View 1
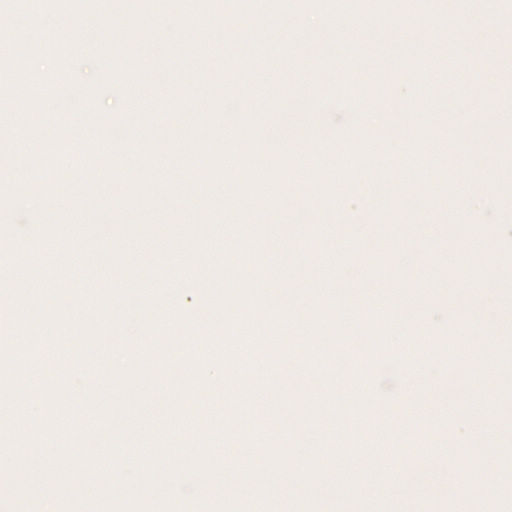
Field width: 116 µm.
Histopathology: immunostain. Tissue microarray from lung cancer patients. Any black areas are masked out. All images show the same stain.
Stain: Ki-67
Tissue: background
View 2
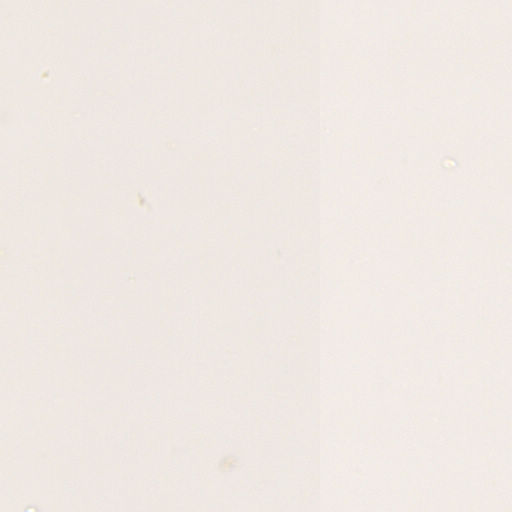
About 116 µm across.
Tissue: background
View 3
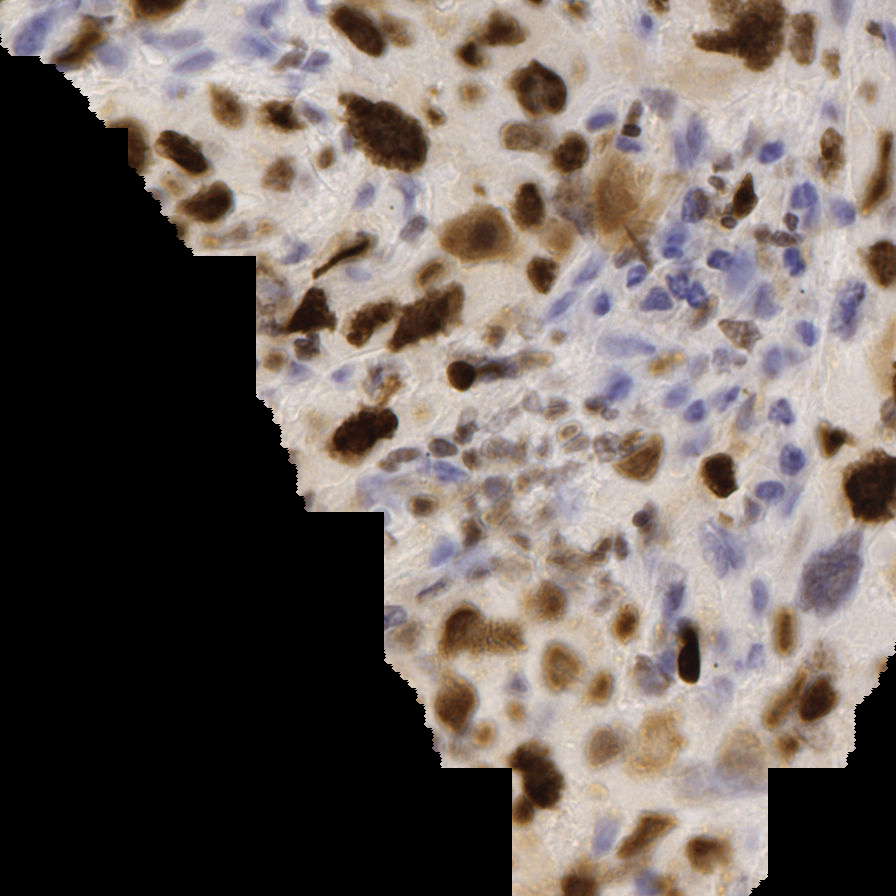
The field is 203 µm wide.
Tissue: tumor
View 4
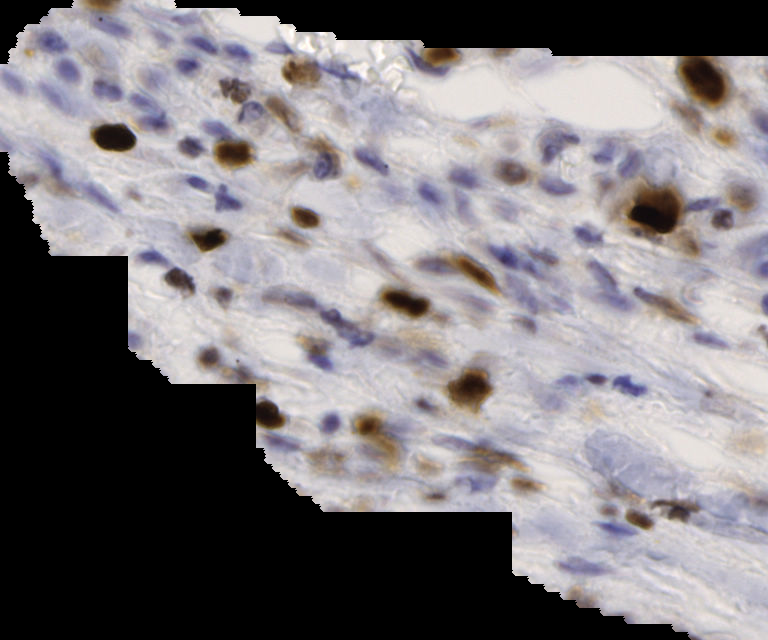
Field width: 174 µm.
Tissue: stroma